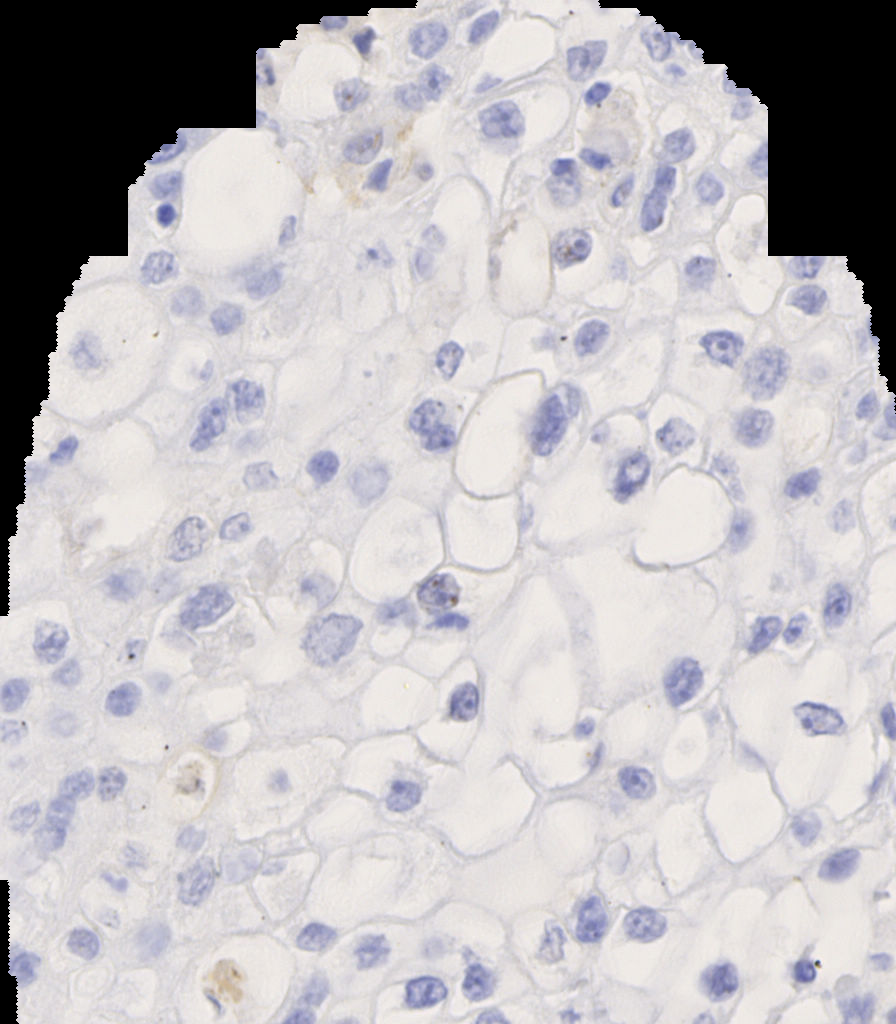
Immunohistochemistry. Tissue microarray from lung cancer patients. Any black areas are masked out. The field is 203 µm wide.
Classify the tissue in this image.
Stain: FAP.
Tumor.